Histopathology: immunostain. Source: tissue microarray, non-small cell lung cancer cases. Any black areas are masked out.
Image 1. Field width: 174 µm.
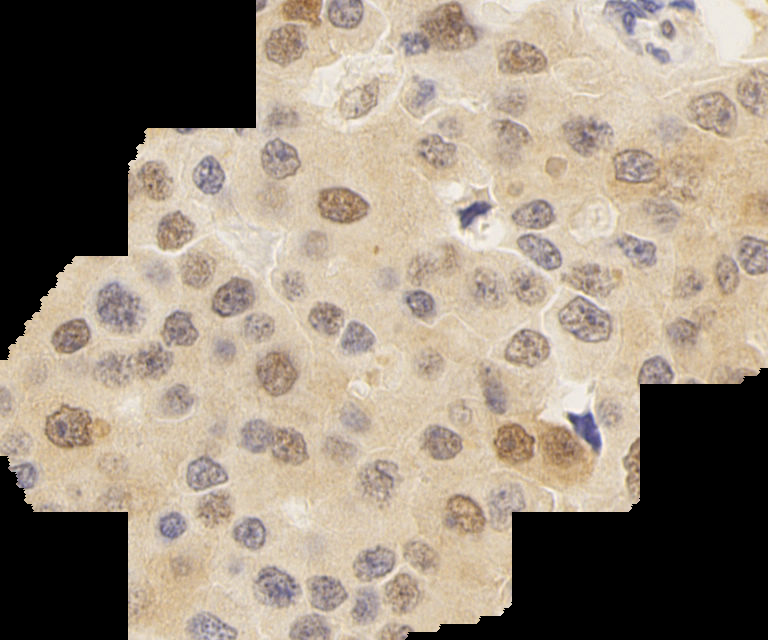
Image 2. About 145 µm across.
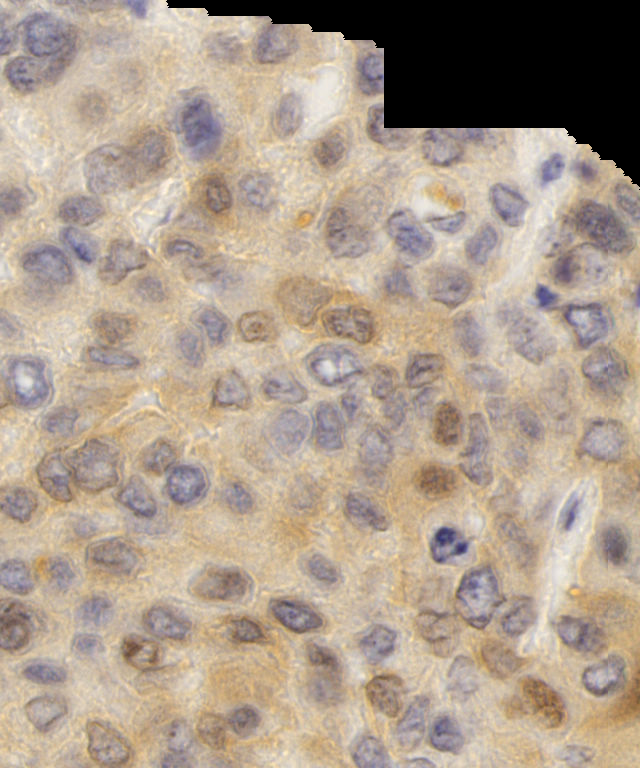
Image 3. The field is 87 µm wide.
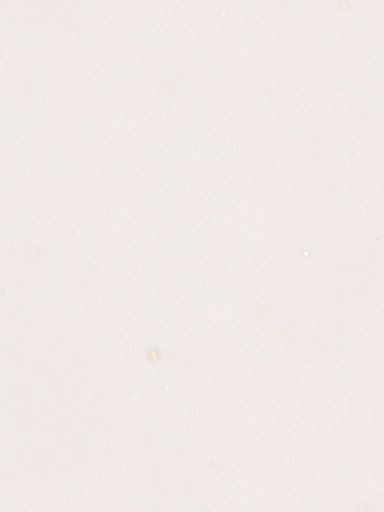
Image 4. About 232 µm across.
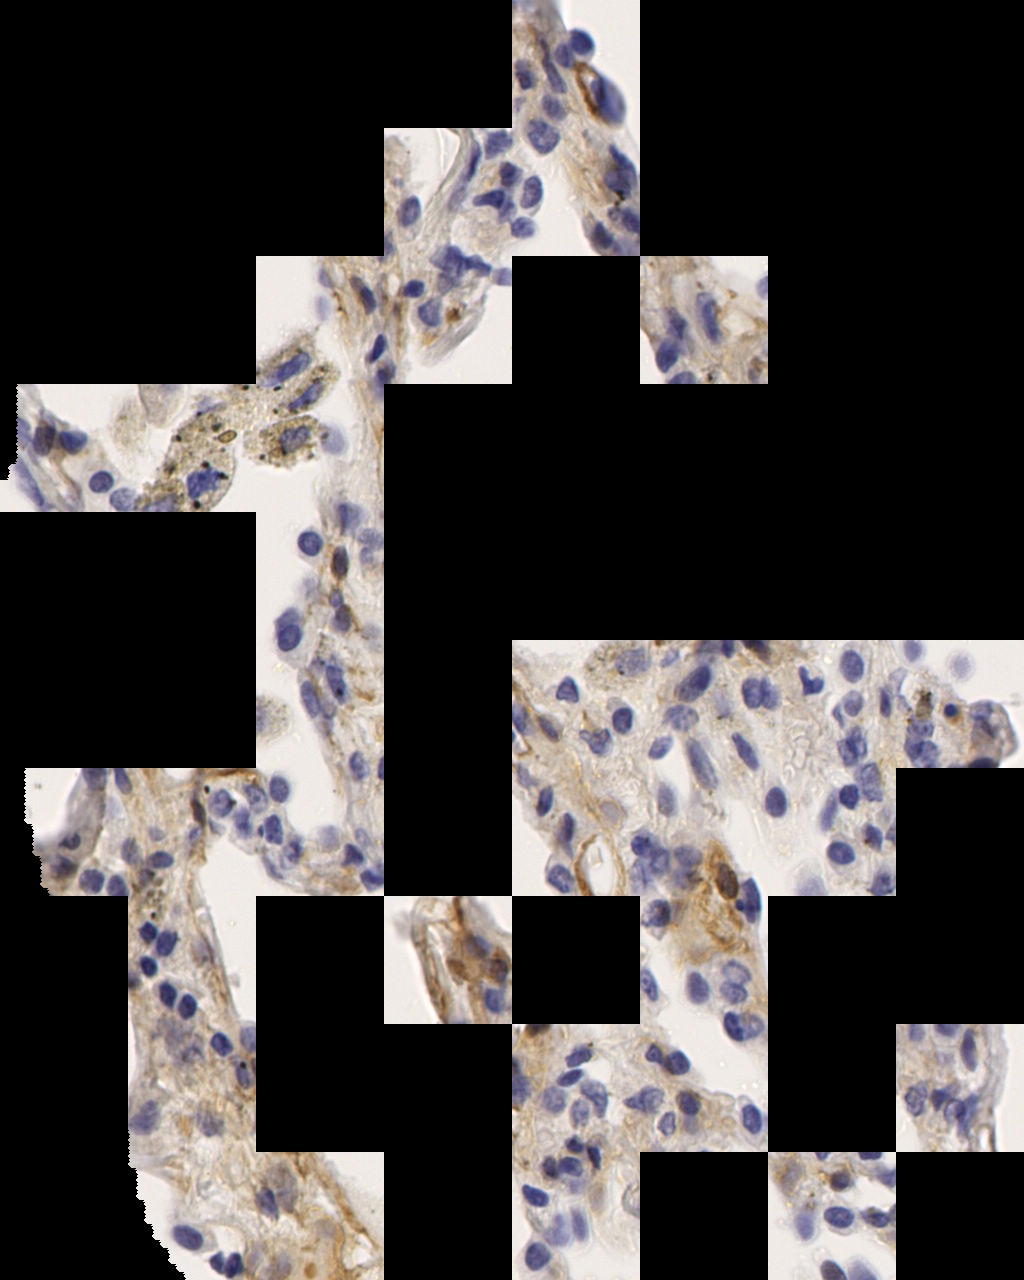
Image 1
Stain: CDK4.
The region was marked as tumor.
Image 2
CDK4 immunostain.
Tumor.
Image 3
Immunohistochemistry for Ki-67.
Labeled "background".
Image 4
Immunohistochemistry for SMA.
Alveoli.